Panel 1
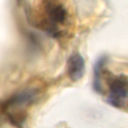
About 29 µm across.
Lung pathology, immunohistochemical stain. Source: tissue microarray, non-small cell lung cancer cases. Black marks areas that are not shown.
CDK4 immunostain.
Alveolar tissue.
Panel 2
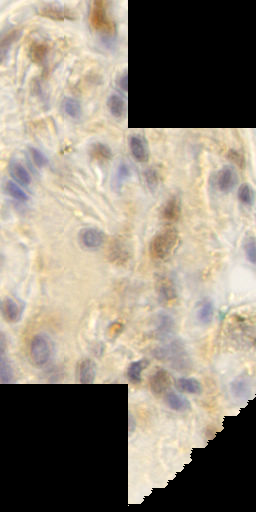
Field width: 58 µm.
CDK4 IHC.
Predominantly alveolar tissue.
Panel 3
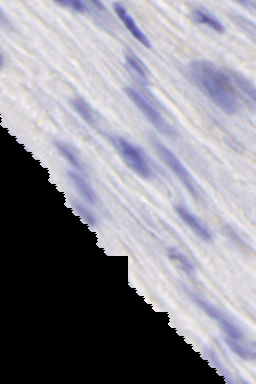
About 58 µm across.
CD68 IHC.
Tissue type: stromal tissue.